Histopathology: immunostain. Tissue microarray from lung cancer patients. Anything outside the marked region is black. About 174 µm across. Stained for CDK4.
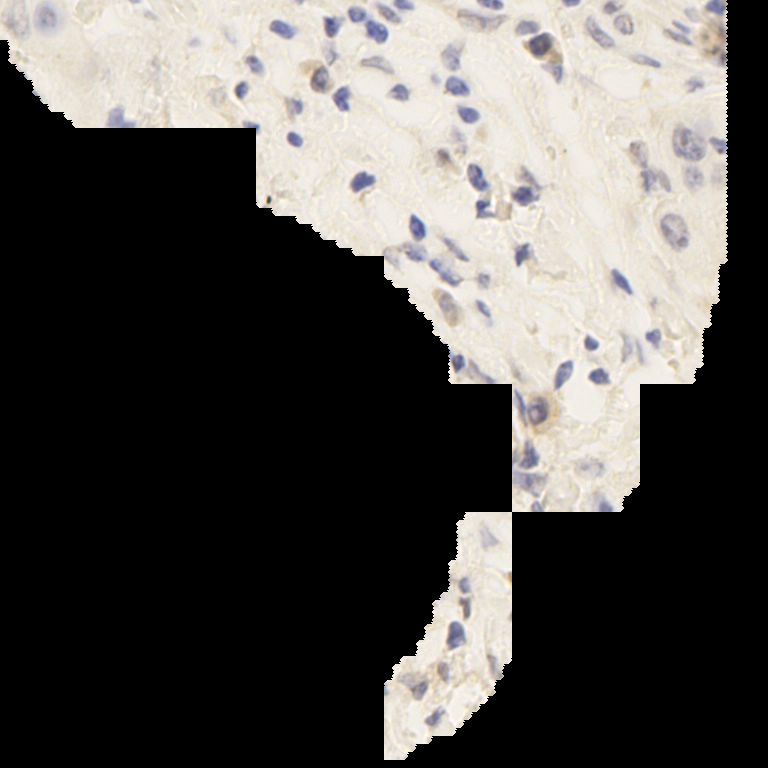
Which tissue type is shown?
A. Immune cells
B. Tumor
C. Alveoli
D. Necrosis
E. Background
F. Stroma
F. Stroma